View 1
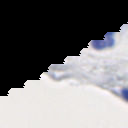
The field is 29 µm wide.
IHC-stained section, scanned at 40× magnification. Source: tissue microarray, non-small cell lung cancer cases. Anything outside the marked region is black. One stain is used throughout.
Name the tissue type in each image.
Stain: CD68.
Alveolar tissue.
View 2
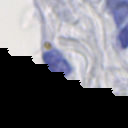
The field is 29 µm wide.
Alveolar tissue.